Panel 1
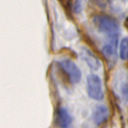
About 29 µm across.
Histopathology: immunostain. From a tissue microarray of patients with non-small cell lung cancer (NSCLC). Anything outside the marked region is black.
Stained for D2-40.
{"tissue": "alveoli"}
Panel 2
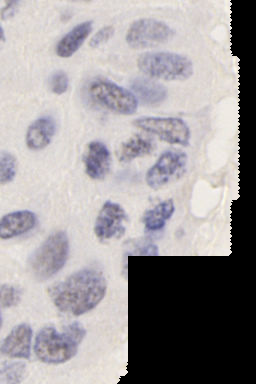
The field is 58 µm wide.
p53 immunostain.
{"tissue": "tumor"}